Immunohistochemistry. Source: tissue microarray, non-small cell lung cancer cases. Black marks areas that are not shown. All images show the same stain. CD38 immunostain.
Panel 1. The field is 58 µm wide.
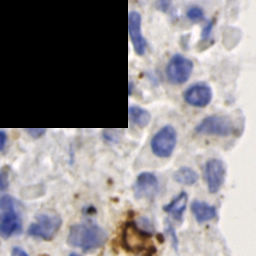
The field consists mainly of alveoli.
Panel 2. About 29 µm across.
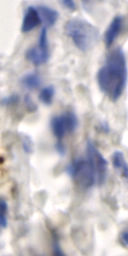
The region was marked as alveoli.
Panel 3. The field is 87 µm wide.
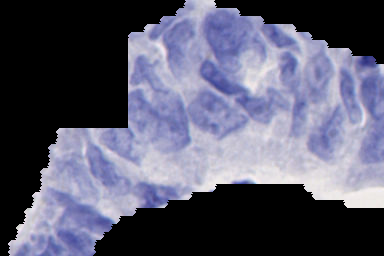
The region was marked as tumor.